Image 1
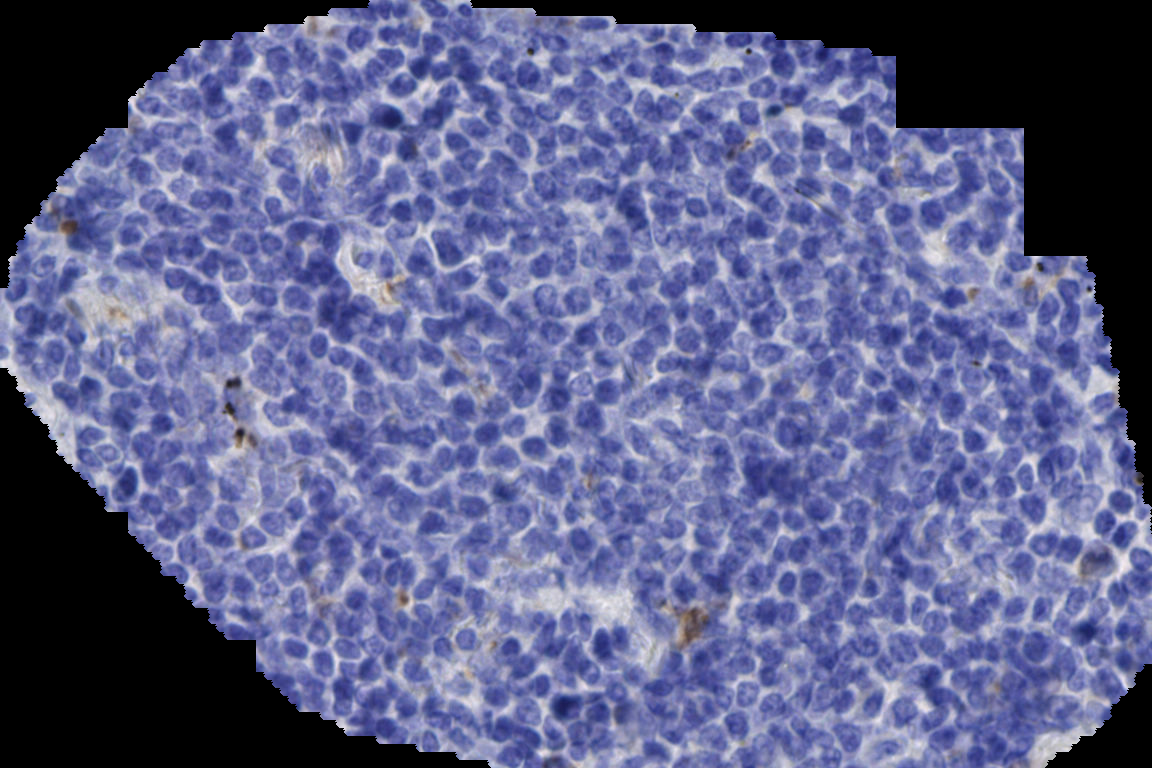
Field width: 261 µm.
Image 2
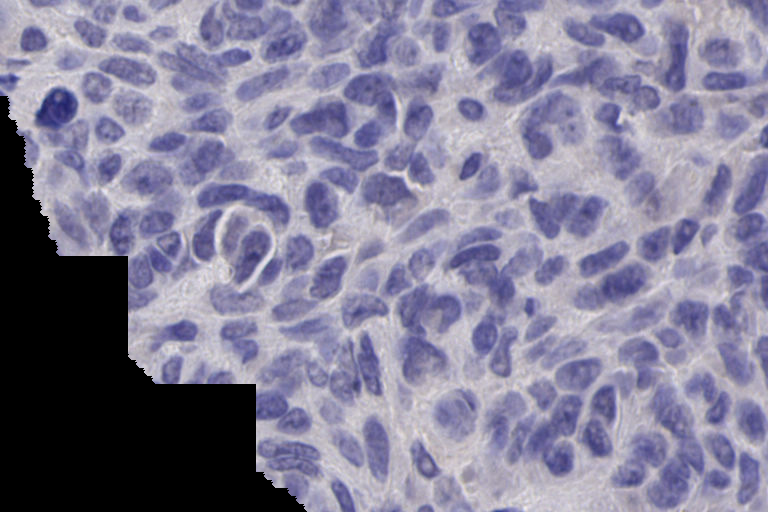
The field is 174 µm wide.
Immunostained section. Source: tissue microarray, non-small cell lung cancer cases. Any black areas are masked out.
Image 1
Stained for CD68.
{"tissue": "immune cells"}
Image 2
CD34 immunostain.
{"tissue": "tumor"}